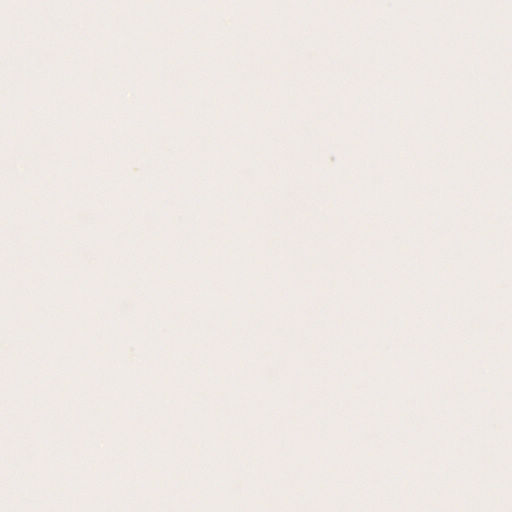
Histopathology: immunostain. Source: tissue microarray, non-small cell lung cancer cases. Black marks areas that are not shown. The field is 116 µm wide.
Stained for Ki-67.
Tissue type: background.